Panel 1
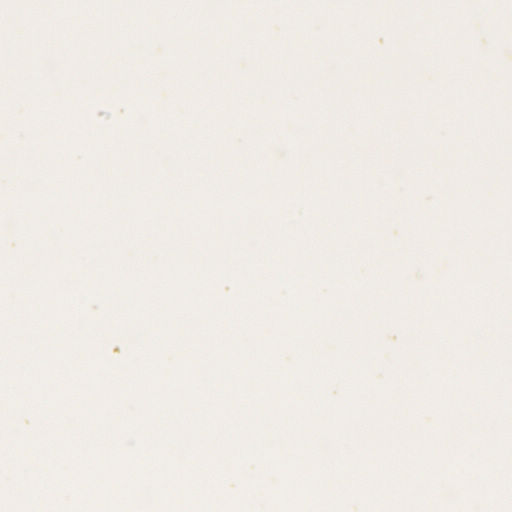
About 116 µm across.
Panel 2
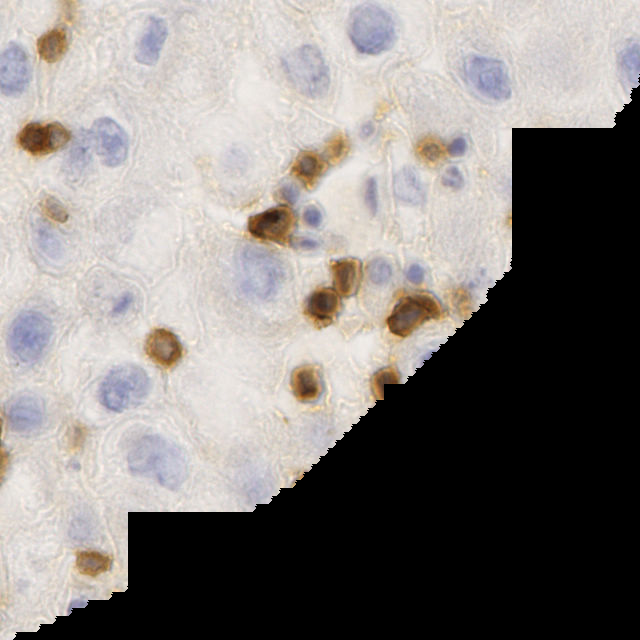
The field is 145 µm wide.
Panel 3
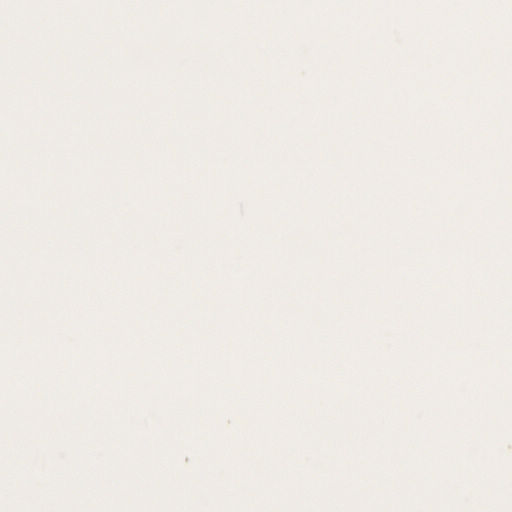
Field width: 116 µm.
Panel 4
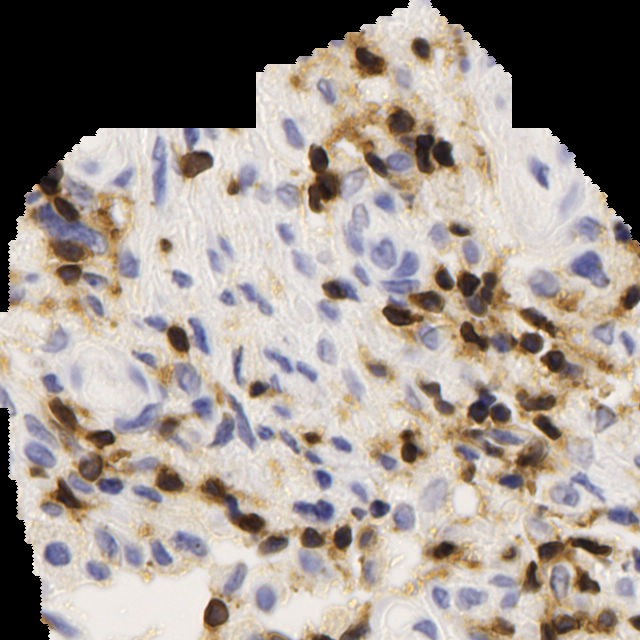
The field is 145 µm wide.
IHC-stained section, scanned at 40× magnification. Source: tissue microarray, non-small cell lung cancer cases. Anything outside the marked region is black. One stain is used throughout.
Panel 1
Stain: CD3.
Labeled "background".
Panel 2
This field shows tumor cells.
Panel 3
Labeled "background".
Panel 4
The region was marked as immune cells.